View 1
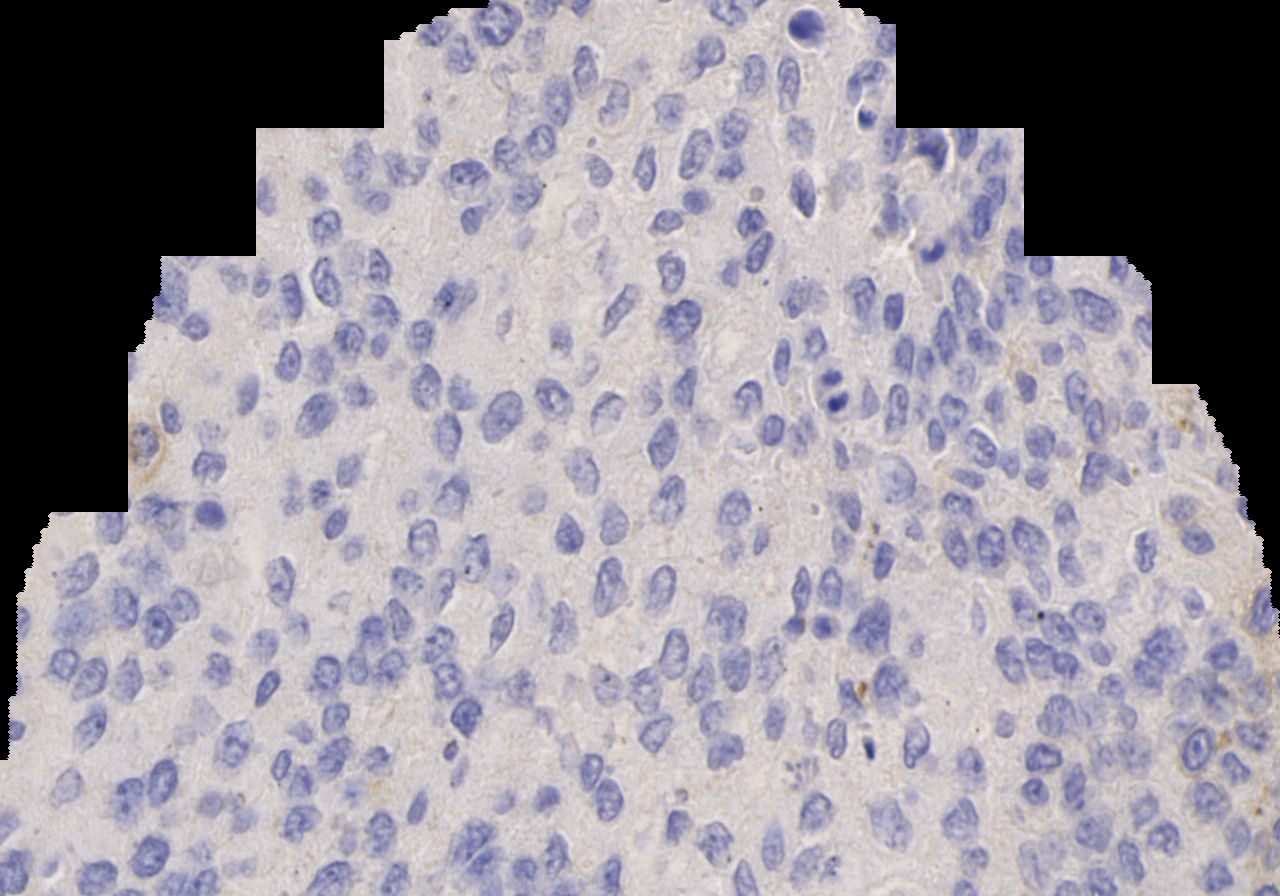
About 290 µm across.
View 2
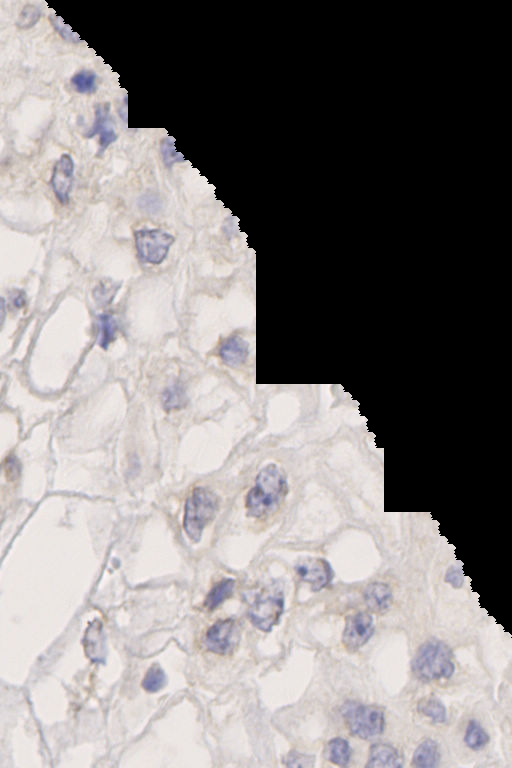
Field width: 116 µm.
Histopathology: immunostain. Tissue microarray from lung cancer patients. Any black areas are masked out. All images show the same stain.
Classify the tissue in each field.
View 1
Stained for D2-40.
Tumor.
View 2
Tumor.